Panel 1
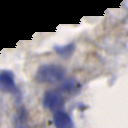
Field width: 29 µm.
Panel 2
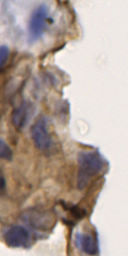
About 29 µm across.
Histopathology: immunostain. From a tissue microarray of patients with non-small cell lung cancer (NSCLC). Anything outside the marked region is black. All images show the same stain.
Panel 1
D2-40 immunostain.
The field consists mainly of alveolar tissue.
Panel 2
Tissue type: alveolar tissue.